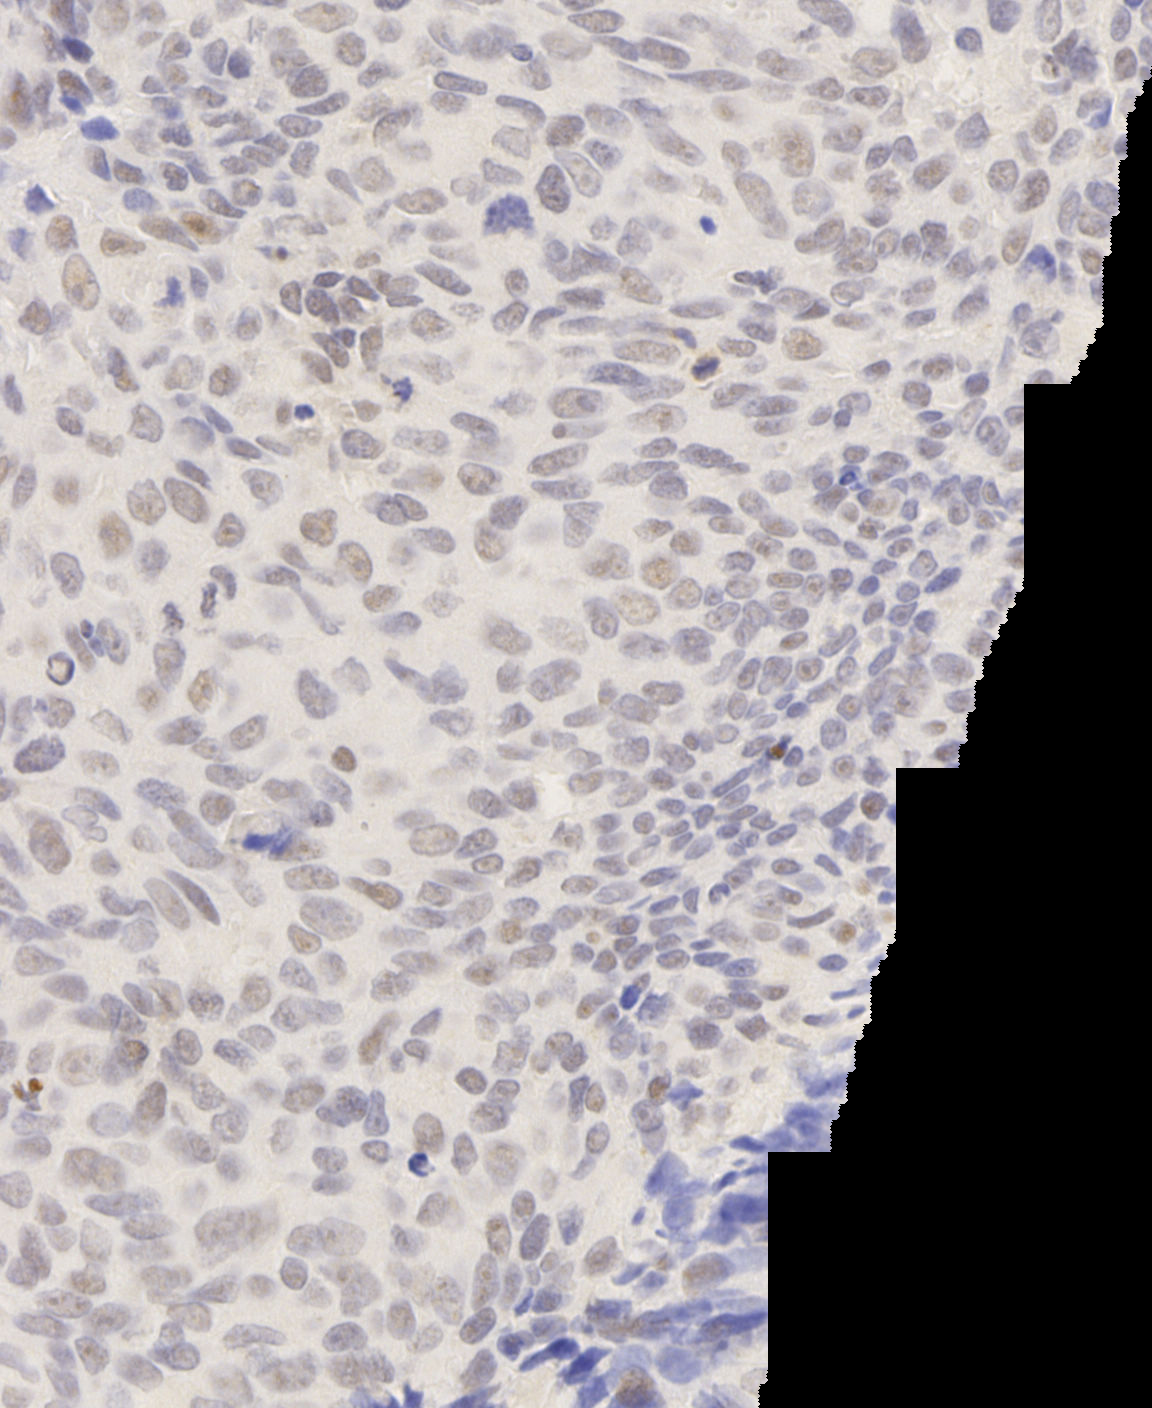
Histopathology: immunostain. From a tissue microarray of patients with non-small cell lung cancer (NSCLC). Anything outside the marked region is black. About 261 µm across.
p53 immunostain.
This field shows tumor cells.